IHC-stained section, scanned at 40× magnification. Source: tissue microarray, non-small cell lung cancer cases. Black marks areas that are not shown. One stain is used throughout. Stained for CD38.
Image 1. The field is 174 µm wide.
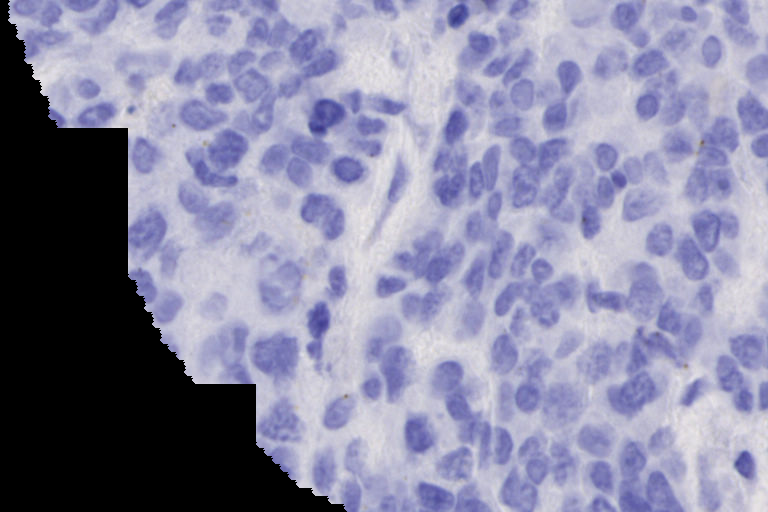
Tissue type: tumor.
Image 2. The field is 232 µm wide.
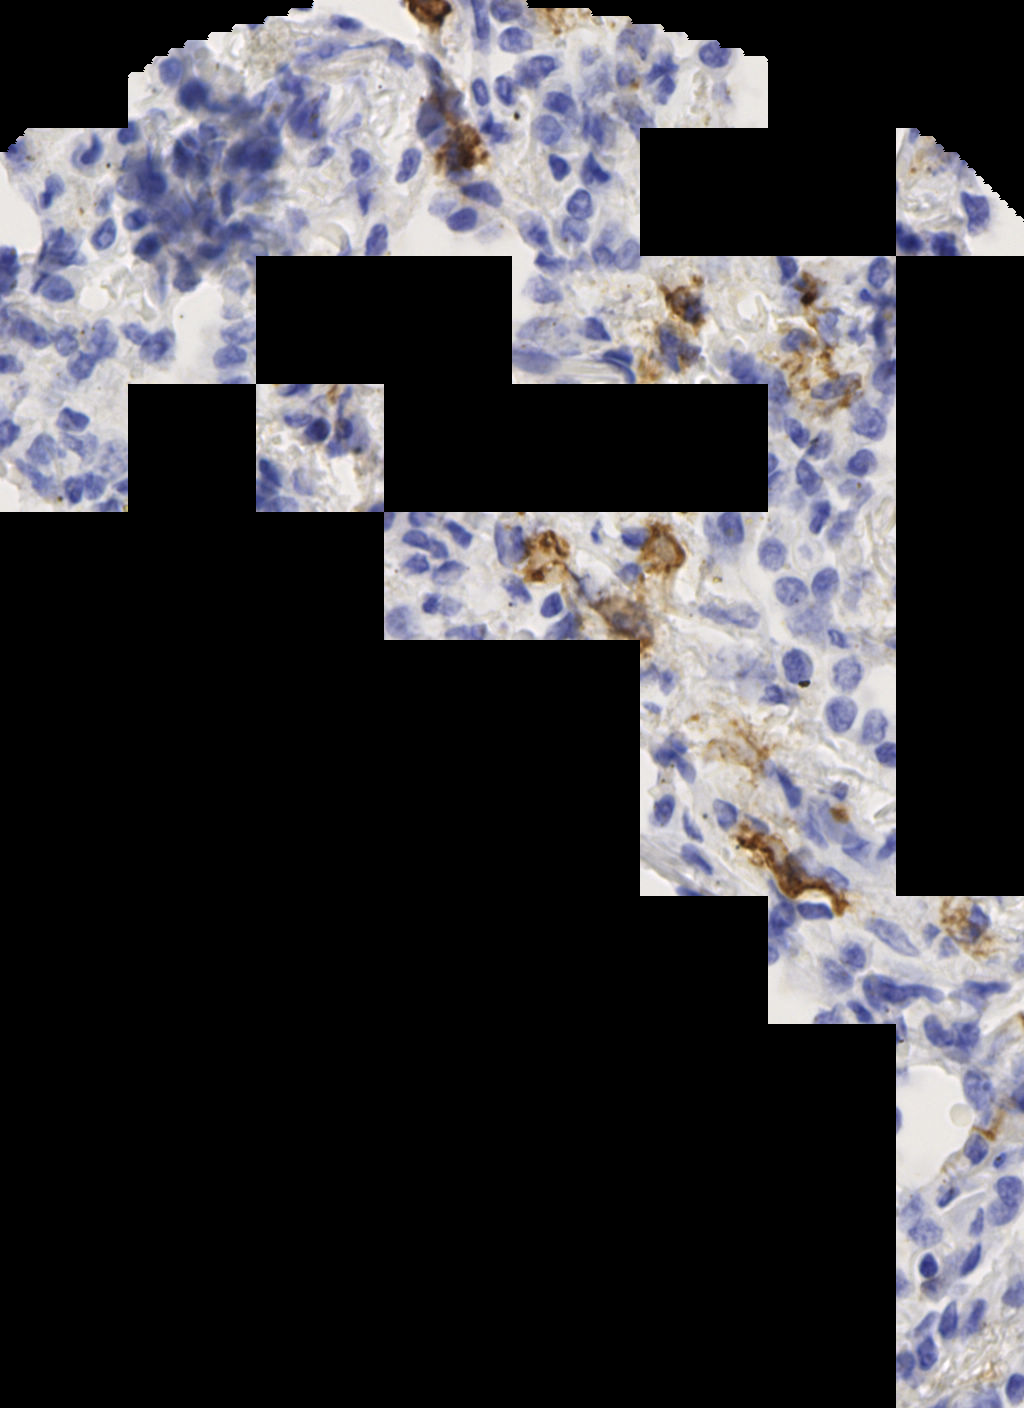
This field shows alveoli.
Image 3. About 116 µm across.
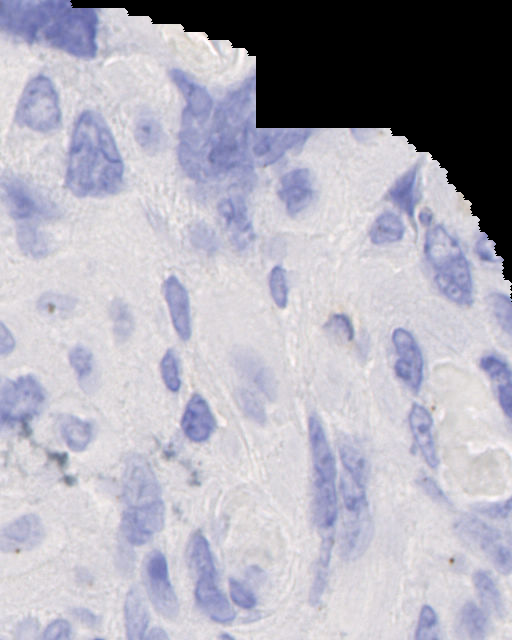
The region was marked as tumor.